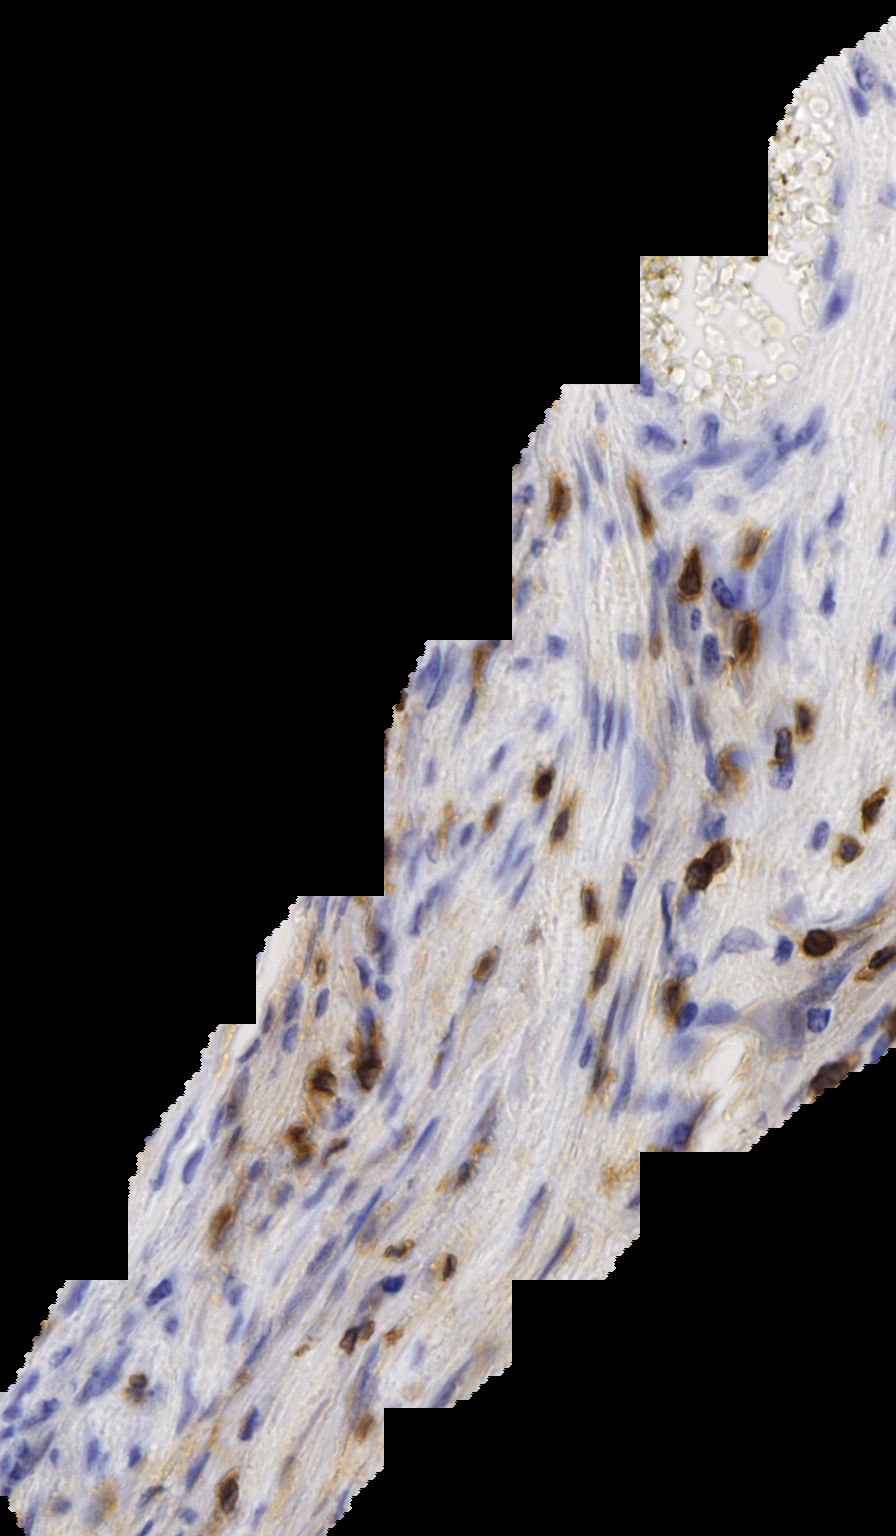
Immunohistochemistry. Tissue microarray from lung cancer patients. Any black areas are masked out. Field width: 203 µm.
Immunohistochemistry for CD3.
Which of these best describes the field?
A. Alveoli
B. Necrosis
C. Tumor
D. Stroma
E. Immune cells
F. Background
D. Stroma